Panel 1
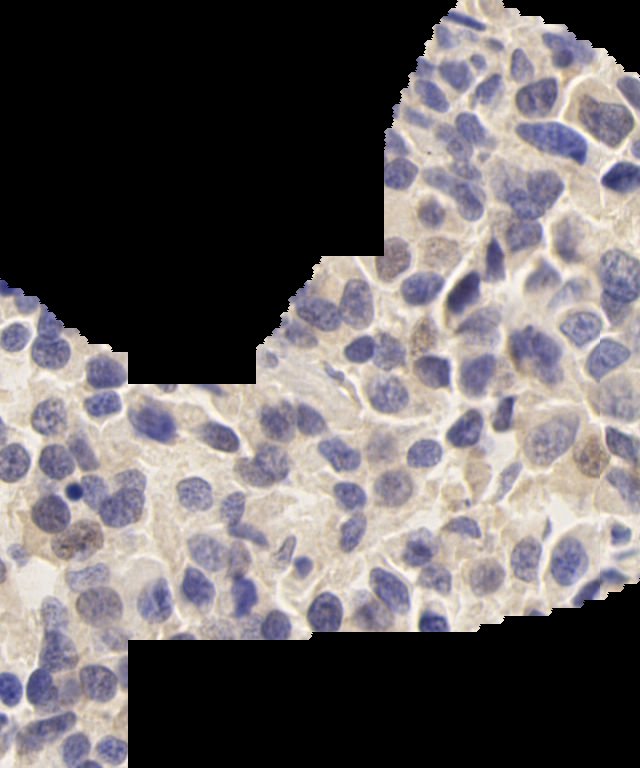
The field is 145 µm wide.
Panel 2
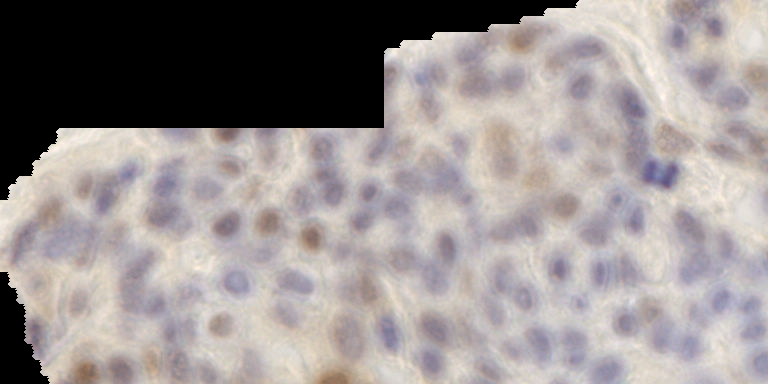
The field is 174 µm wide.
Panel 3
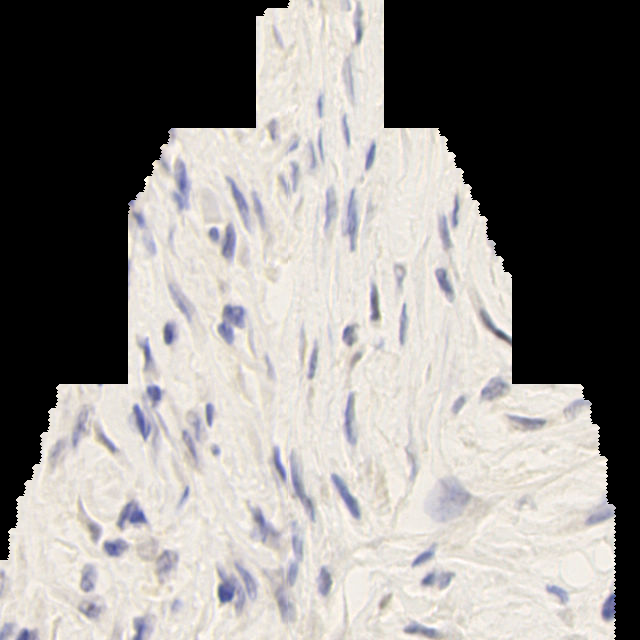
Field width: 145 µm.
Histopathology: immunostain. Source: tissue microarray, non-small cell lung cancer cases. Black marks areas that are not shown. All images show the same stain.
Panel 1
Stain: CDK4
Tissue: tumor
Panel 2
Tissue: tumor
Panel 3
Tissue: stroma